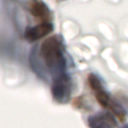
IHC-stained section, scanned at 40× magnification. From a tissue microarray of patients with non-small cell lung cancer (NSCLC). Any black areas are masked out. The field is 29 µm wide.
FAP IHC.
The region was marked as alveolar tissue.